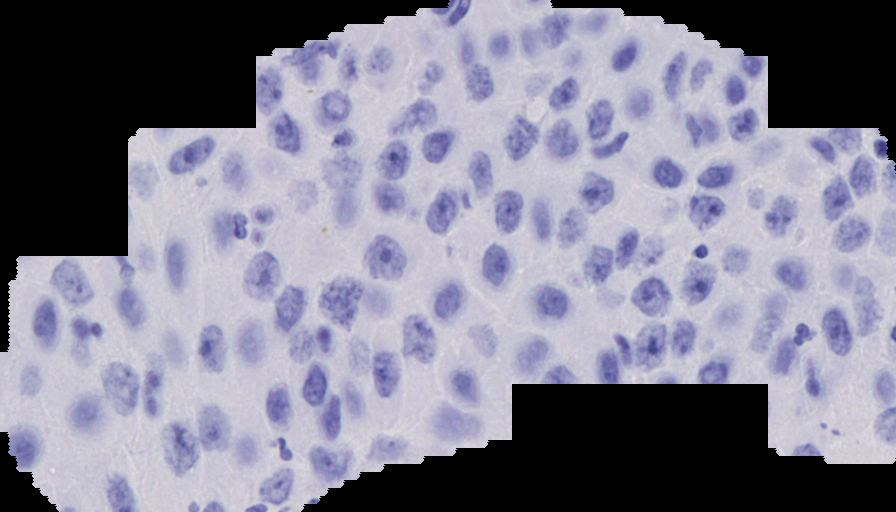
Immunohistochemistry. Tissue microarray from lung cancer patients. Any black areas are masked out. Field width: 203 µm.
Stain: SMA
Tissue: tumor